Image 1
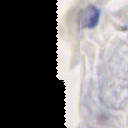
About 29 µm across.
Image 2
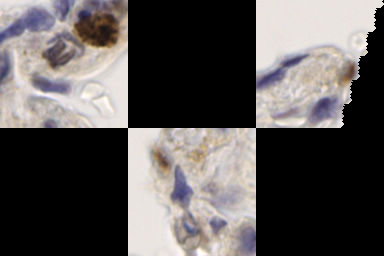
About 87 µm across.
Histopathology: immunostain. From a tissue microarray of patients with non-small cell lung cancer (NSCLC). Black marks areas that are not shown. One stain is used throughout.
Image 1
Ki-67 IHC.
Predominantly alveolar tissue.
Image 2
Predominantly alveolar tissue.